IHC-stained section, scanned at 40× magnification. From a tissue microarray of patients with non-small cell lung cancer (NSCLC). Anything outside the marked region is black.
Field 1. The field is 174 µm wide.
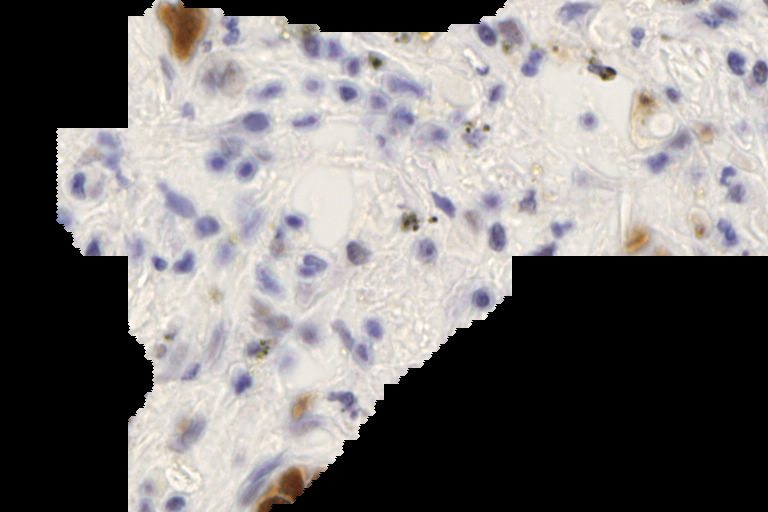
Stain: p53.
The field consists mainly of stromal tissue.
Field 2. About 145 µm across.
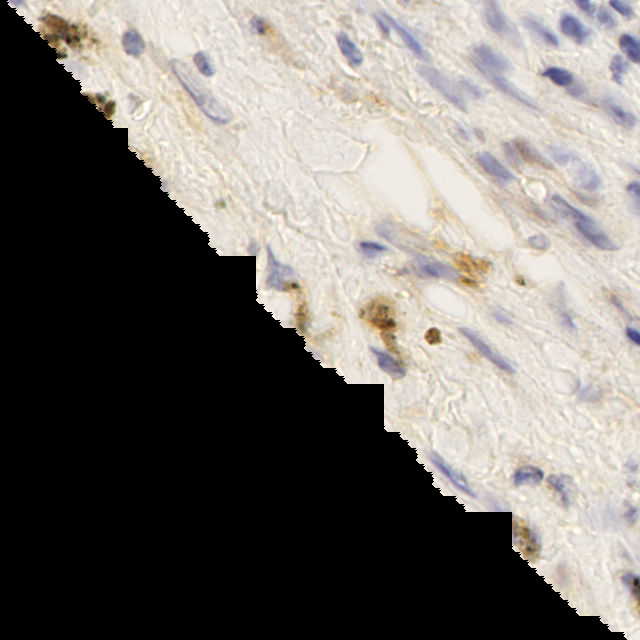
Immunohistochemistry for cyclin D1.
This field shows stromal tissue.
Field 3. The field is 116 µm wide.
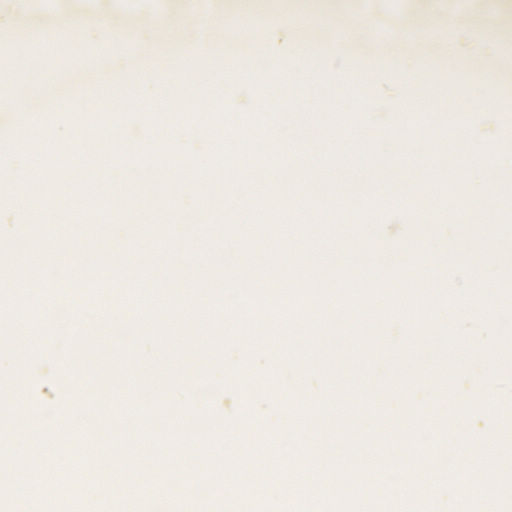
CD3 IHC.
Background.
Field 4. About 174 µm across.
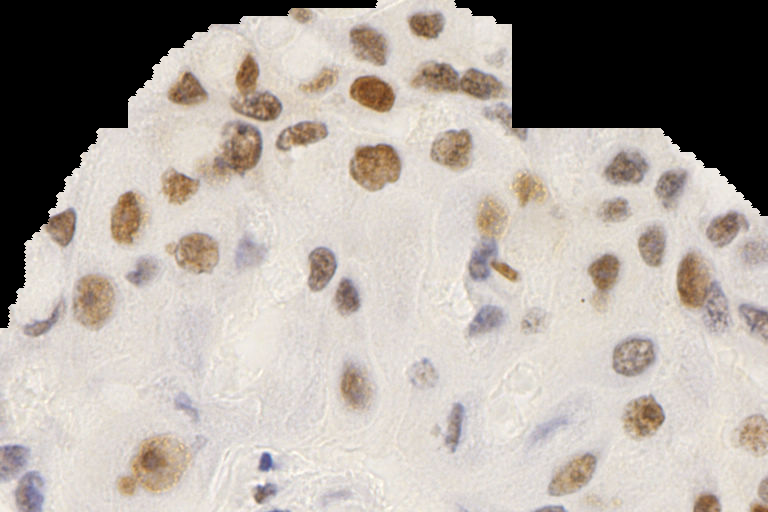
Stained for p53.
This field shows tumor.